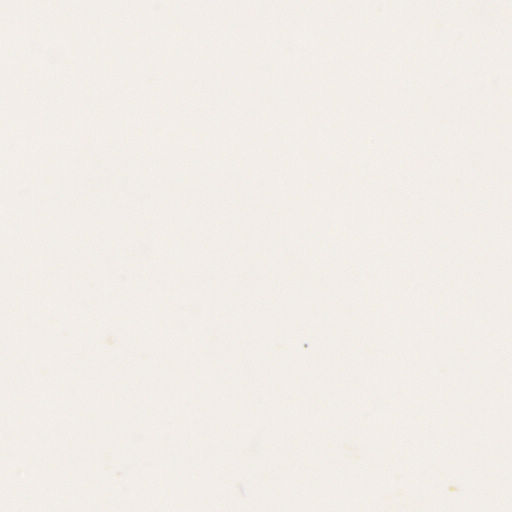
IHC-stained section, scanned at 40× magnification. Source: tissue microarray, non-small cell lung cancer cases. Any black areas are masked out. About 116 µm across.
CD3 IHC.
Labeled "background".